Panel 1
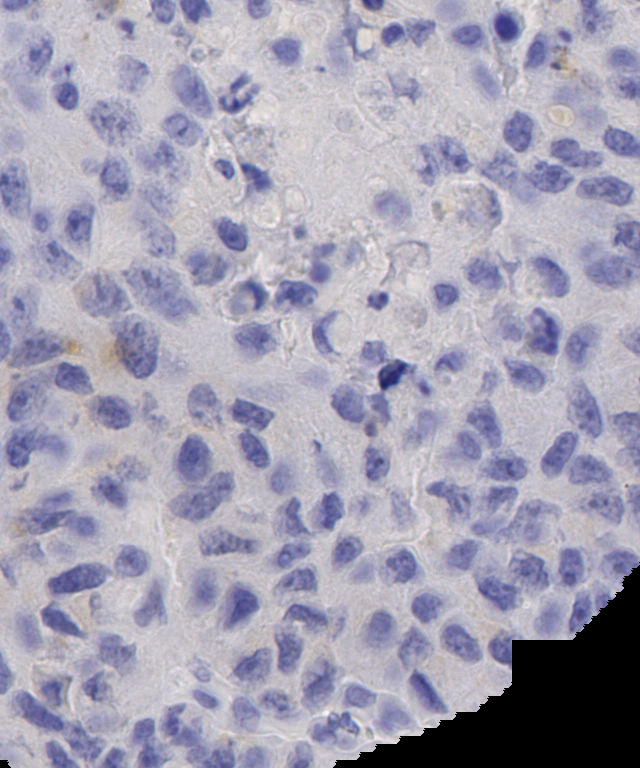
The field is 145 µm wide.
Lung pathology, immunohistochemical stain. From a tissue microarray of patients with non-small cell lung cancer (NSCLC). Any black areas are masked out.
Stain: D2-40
Tissue: tumor
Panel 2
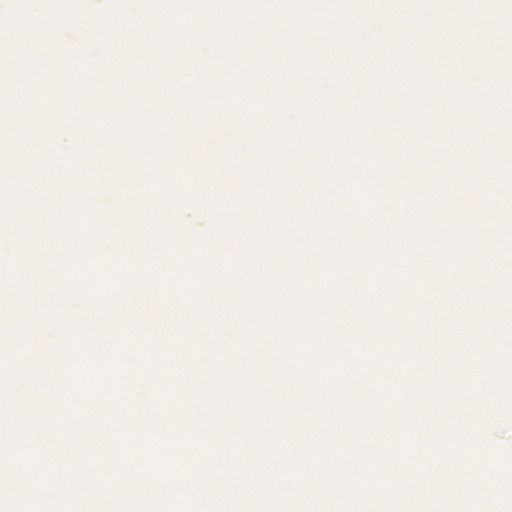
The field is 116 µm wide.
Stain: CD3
Tissue: background